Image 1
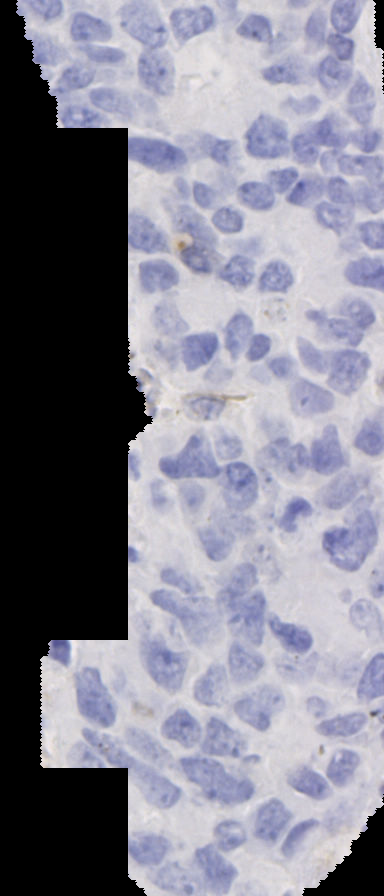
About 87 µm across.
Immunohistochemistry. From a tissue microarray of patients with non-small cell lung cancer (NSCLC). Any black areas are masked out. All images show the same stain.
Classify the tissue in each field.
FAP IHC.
Tumor tissue.
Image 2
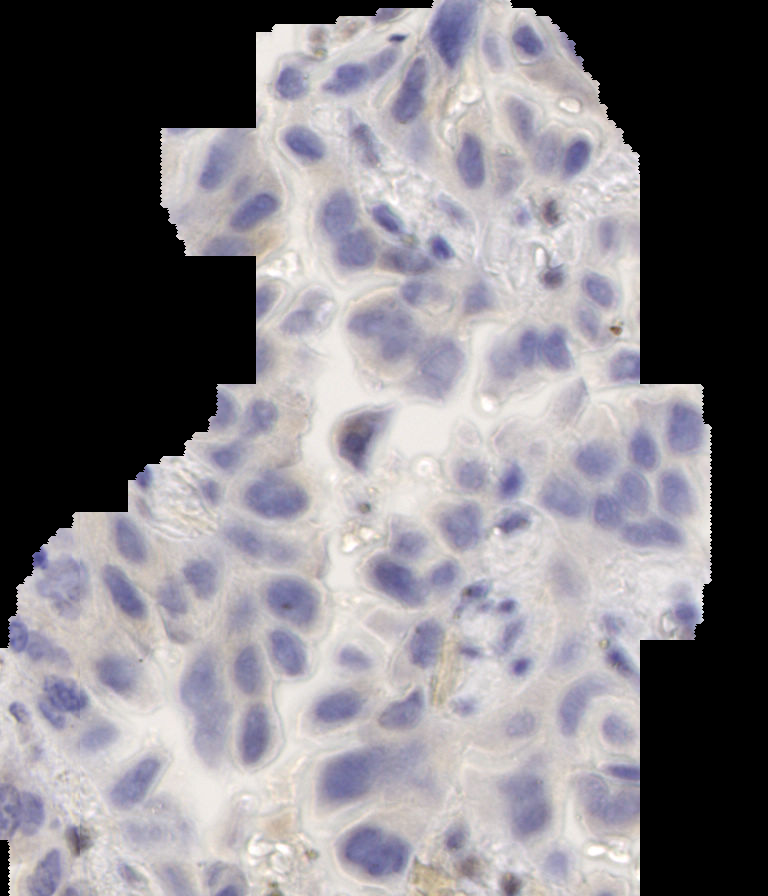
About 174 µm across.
Tumor tissue.